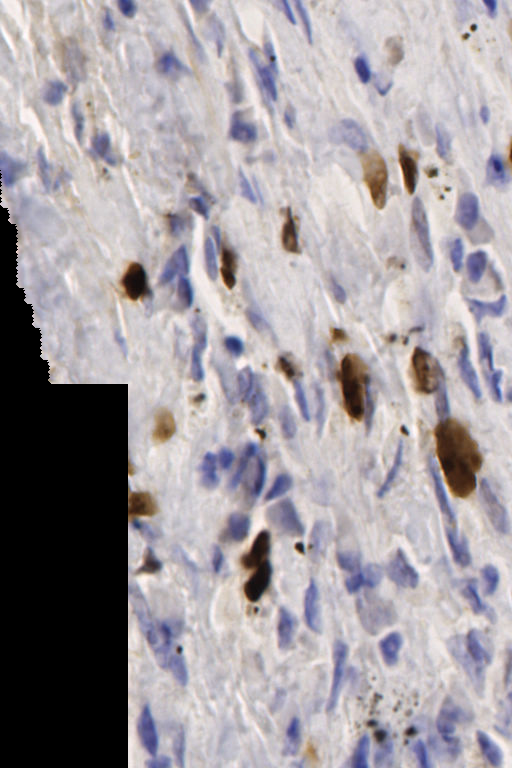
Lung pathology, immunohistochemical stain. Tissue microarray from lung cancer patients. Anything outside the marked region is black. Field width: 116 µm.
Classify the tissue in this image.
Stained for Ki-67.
Stromal tissue.